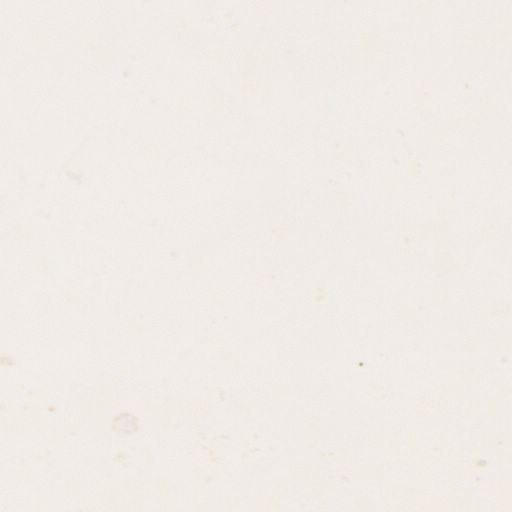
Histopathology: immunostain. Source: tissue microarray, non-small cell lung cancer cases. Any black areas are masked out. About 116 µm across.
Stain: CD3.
Background.